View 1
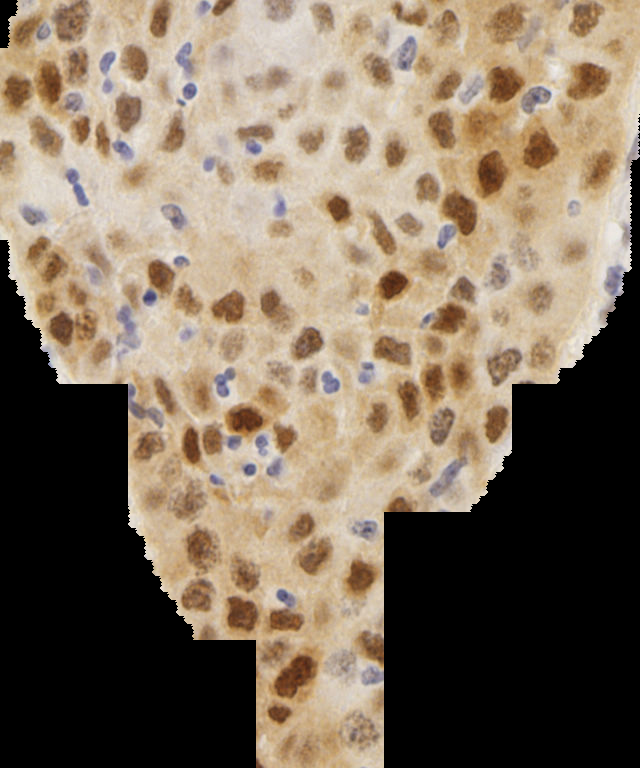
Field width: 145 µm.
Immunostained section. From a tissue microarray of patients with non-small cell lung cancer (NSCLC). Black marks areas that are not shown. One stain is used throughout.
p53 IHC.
{"tissue": "tumor"}
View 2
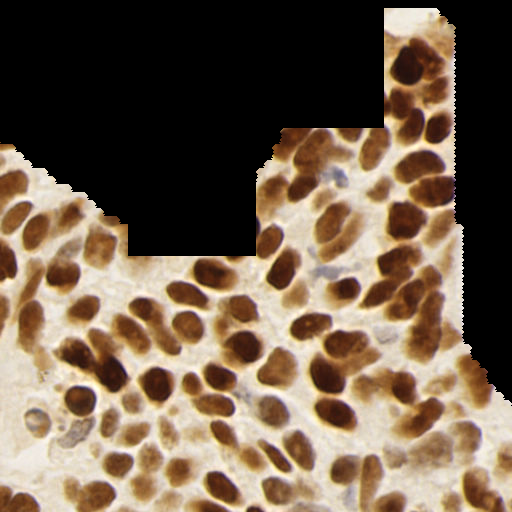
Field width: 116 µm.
{"tissue": "tumor"}
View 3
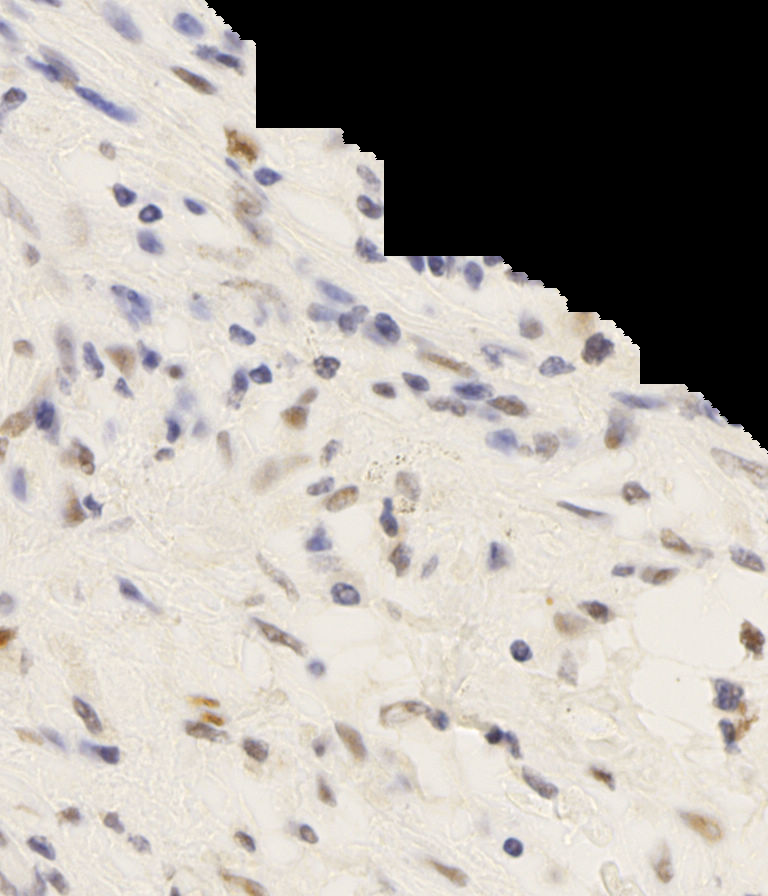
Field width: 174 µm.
{"tissue": "stroma"}
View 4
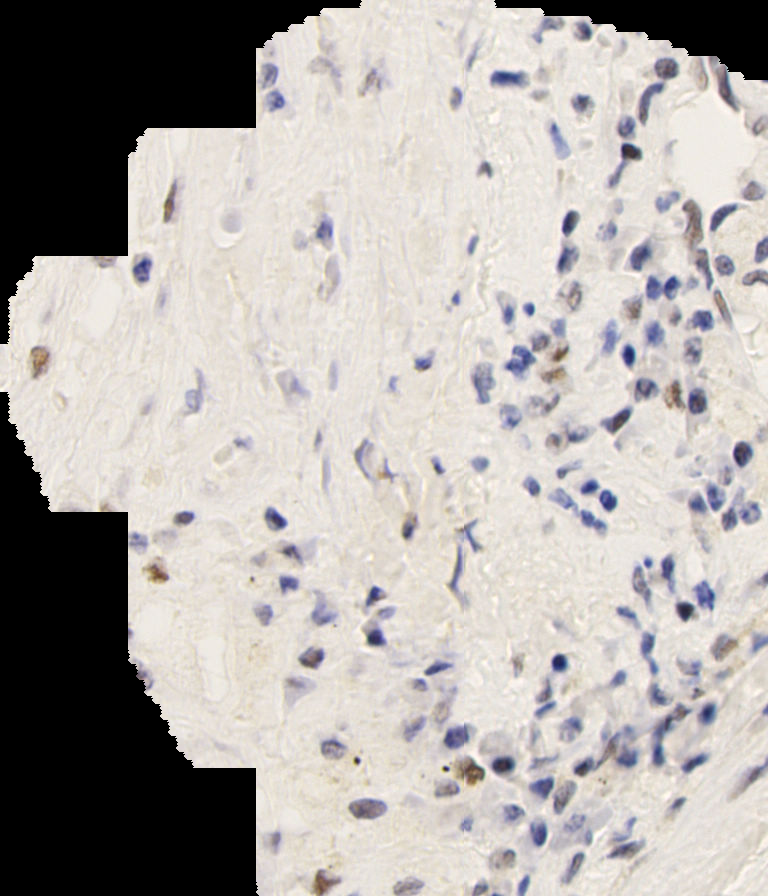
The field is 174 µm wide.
{"tissue": "stroma"}
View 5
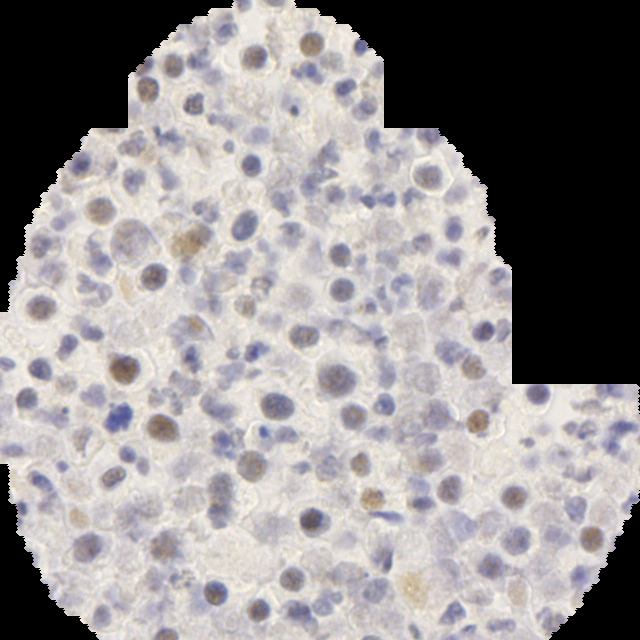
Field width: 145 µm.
{"tissue": "necrosis"}